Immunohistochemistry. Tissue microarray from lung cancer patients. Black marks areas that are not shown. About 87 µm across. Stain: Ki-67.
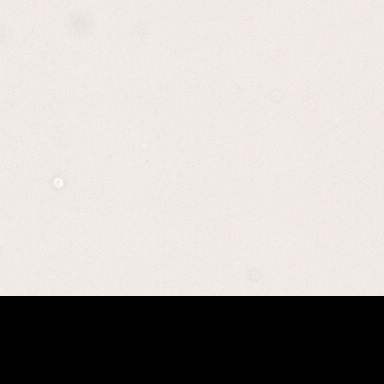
Tissue type: background.